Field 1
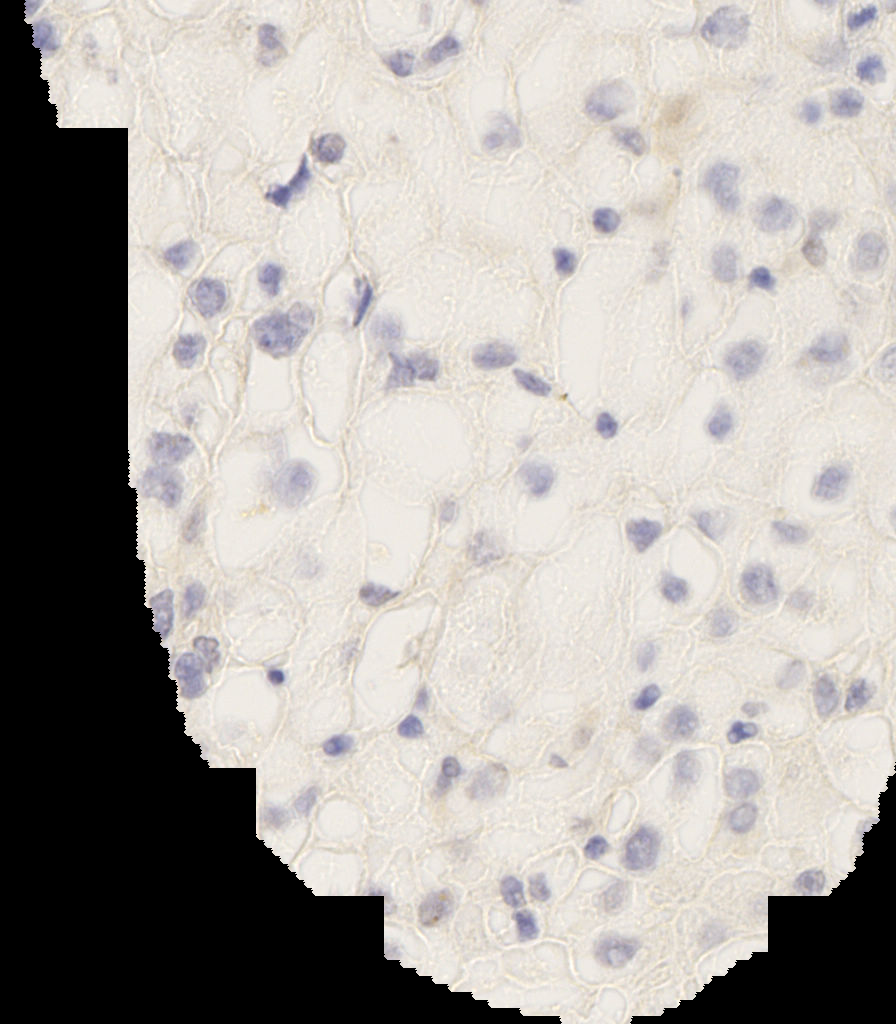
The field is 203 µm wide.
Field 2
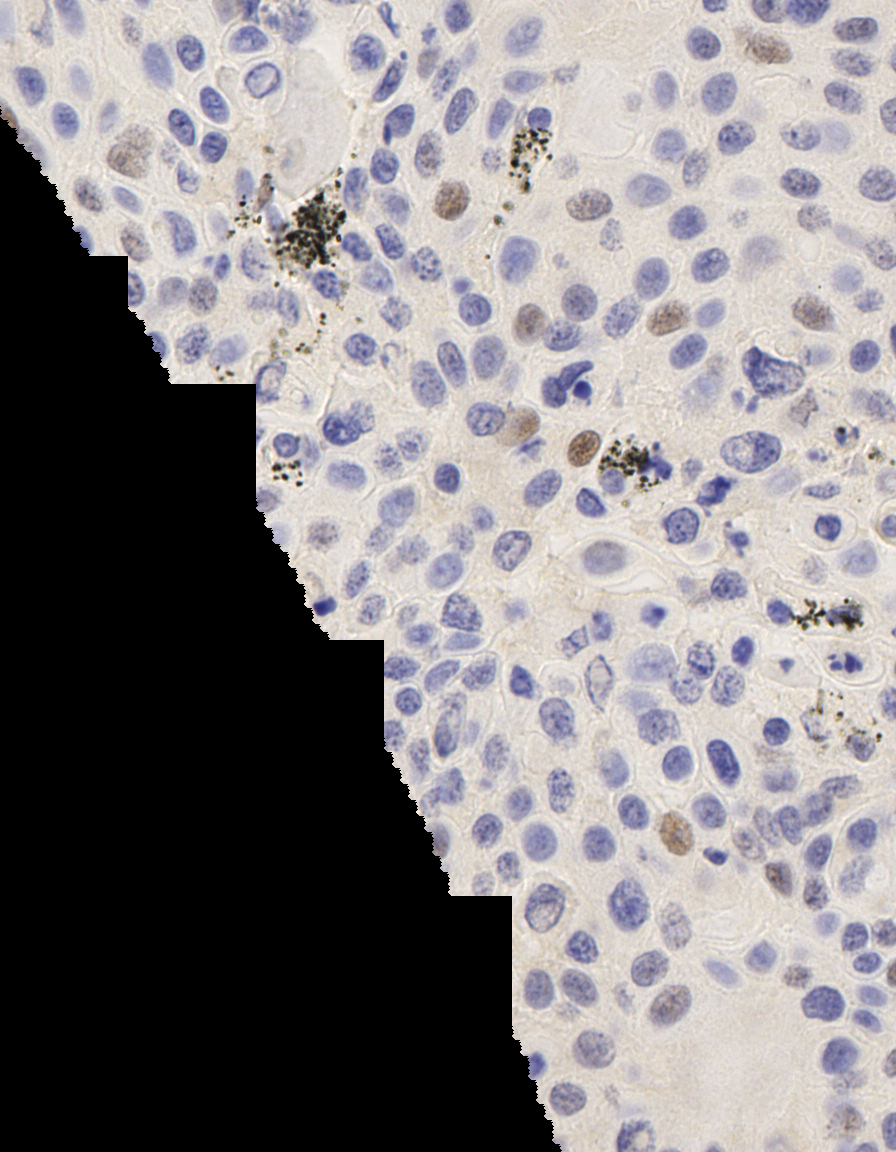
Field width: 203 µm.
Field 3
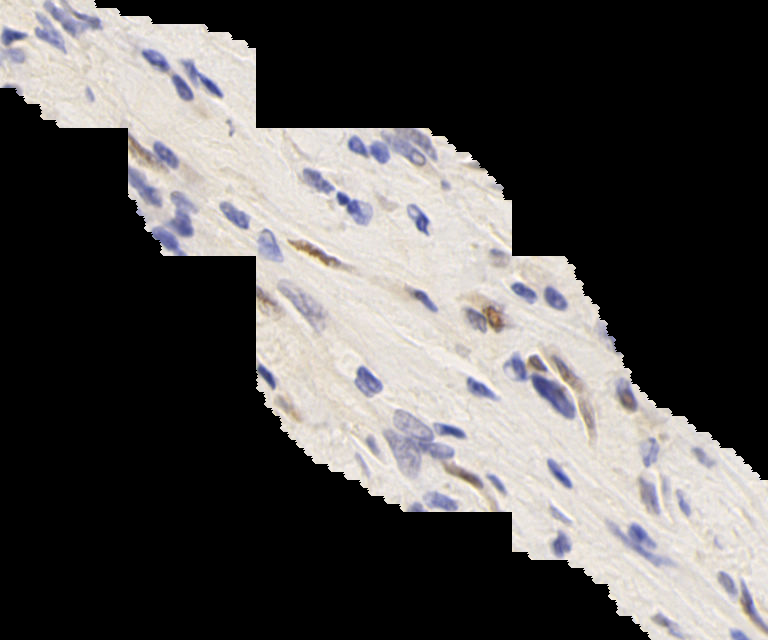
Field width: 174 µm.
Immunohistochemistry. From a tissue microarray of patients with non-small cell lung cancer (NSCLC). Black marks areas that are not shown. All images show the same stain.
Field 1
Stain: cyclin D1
Tissue: tumor
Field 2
Tissue: tumor
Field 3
Tissue: stroma